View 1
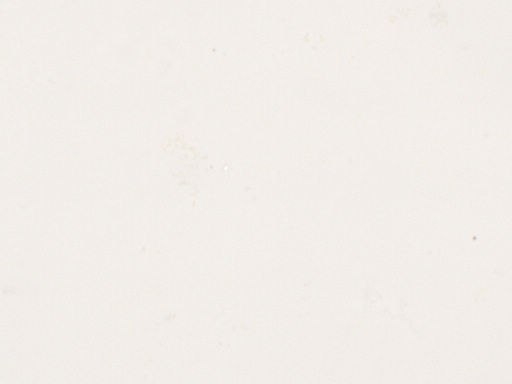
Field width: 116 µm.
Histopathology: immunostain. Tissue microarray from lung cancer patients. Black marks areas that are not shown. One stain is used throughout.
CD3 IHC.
{"tissue": "background"}
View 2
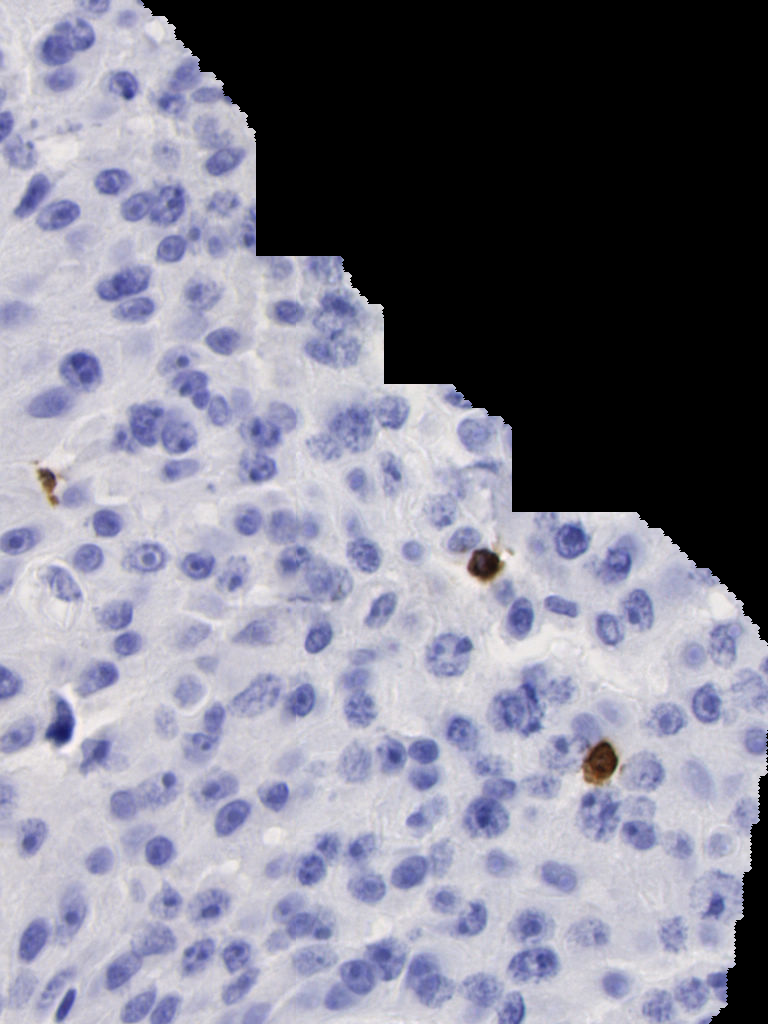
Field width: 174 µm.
{"tissue": "tumor"}